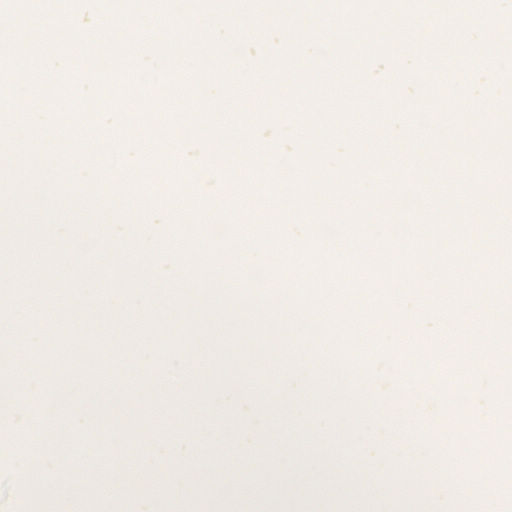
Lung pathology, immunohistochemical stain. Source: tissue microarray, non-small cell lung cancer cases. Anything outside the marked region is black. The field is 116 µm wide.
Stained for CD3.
Background.